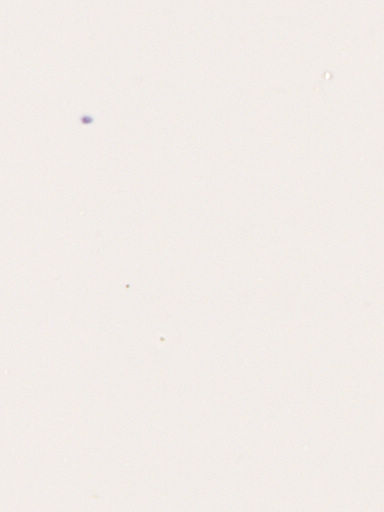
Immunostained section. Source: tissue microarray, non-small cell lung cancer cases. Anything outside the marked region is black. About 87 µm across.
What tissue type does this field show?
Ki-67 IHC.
Background.